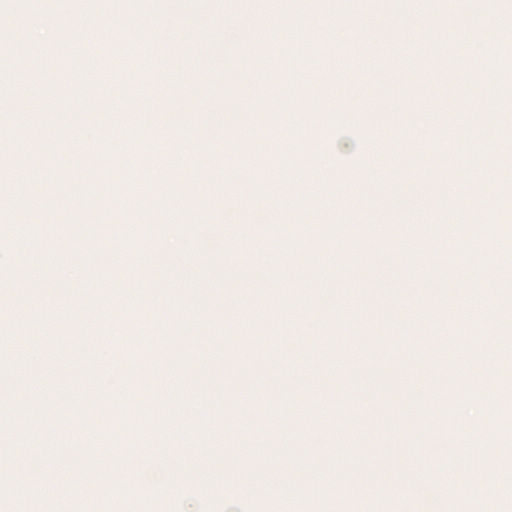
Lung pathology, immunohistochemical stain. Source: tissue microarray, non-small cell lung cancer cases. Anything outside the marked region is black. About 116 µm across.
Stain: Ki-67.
Labeled "background".